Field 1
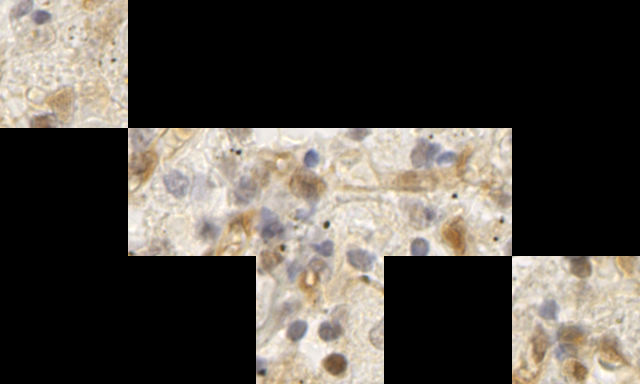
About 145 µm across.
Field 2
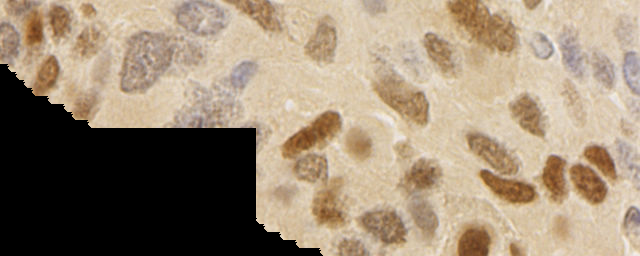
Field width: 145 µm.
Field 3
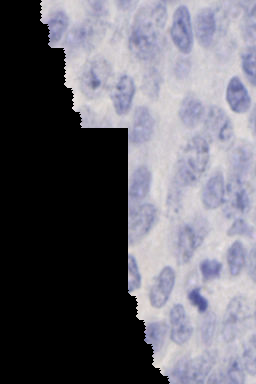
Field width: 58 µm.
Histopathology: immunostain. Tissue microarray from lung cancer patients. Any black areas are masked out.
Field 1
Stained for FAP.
{"tissue": "alveoli"}
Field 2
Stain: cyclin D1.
{"tissue": "tumor"}
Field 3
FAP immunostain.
{"tissue": "tumor"}